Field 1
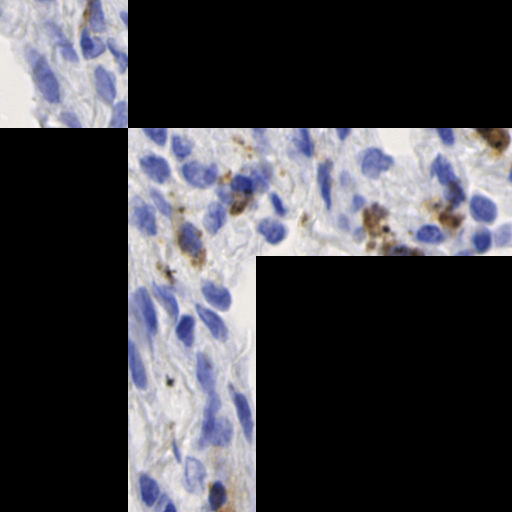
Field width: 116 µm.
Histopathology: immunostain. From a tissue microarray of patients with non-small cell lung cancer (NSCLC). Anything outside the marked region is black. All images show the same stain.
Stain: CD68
Tissue: alveoli
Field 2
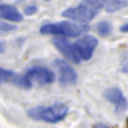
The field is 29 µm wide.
Tissue: alveoli